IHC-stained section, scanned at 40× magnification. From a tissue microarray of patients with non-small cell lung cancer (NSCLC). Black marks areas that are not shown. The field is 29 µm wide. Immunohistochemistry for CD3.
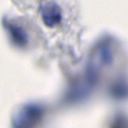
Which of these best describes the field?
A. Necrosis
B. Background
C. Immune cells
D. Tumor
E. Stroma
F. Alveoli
F. Alveoli